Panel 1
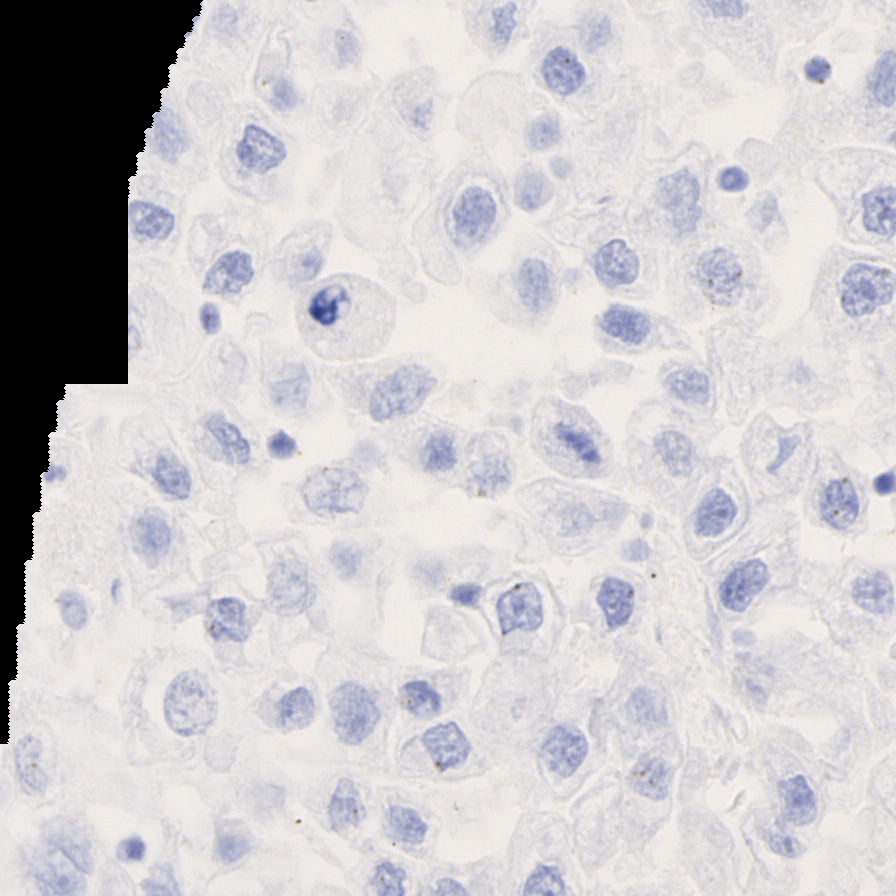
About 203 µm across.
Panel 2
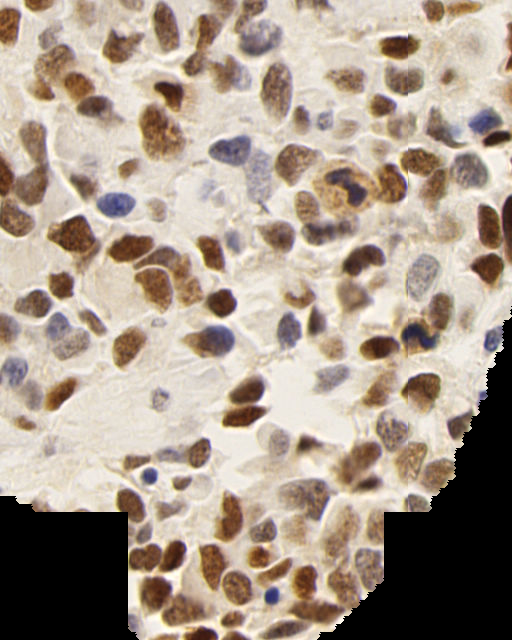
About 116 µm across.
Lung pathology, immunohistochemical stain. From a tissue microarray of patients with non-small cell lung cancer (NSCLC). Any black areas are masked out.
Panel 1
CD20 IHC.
Tumor cells.
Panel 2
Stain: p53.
Tissue type: tumor cells.